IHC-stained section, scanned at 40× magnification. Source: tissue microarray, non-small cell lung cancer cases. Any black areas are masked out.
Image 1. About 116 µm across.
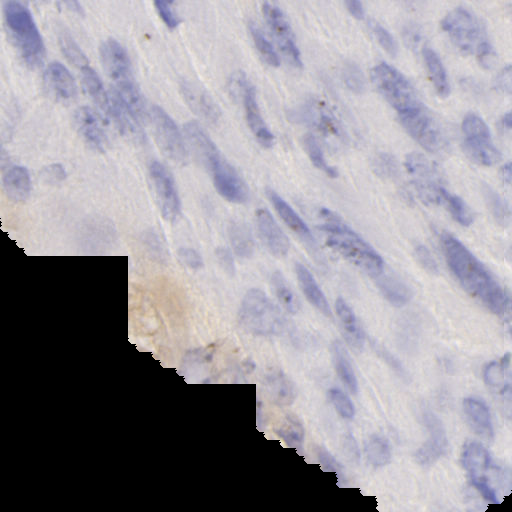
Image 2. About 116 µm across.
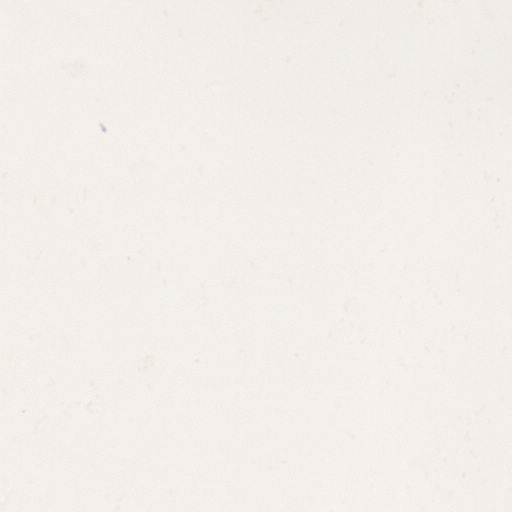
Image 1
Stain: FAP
Tissue: stroma
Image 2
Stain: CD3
Tissue: background